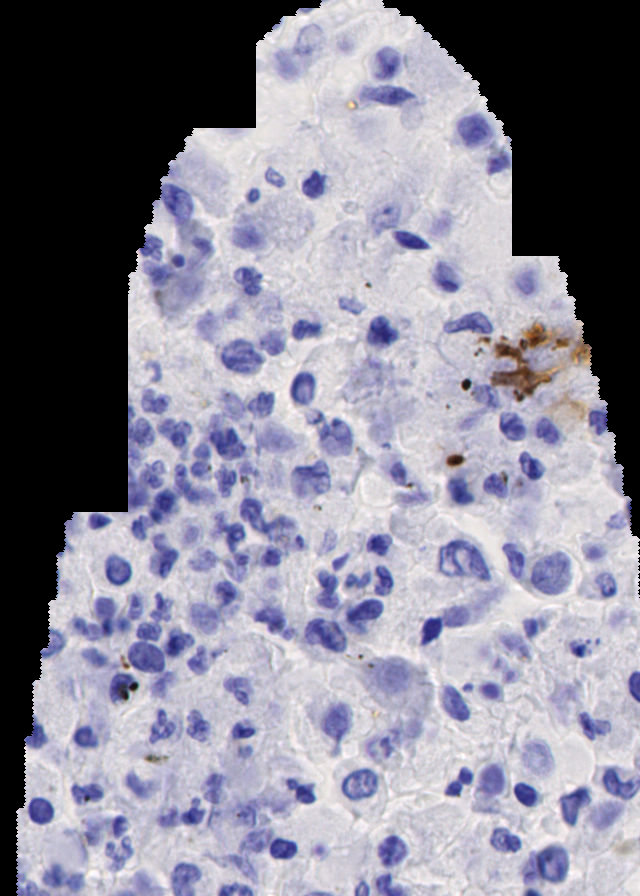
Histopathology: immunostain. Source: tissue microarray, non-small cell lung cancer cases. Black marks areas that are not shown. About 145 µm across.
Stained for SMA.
The region was marked as tumor cells.